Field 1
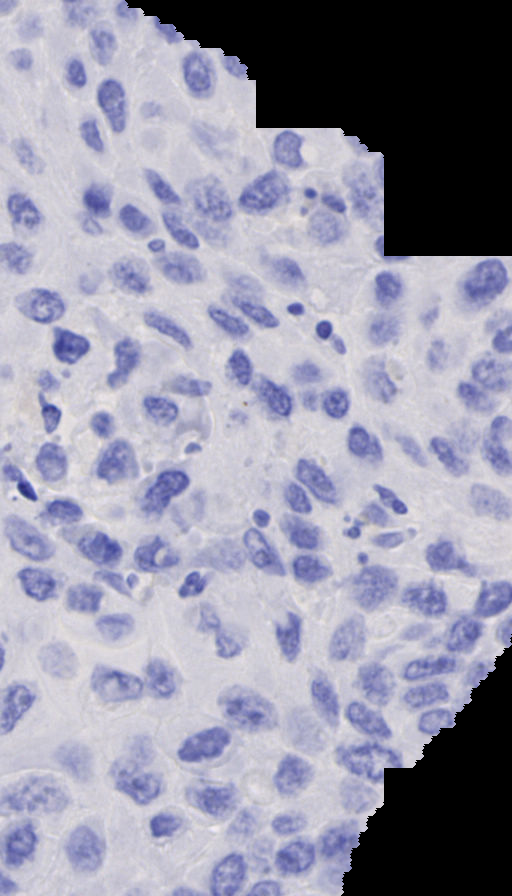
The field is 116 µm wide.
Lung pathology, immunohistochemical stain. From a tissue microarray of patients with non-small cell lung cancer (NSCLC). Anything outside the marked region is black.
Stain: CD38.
{"tissue": "tumor"}
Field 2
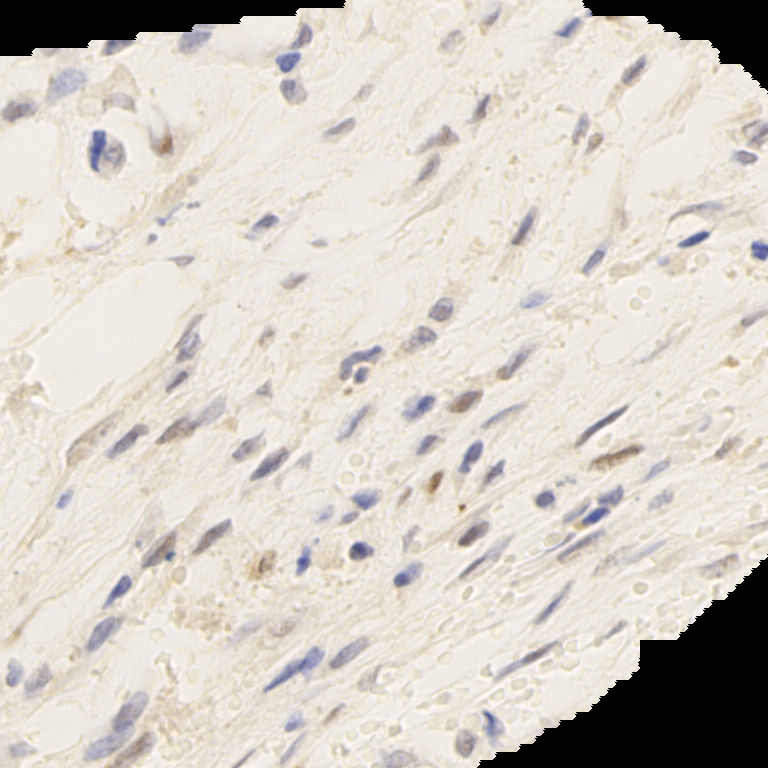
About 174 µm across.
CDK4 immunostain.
{"tissue": "stroma"}
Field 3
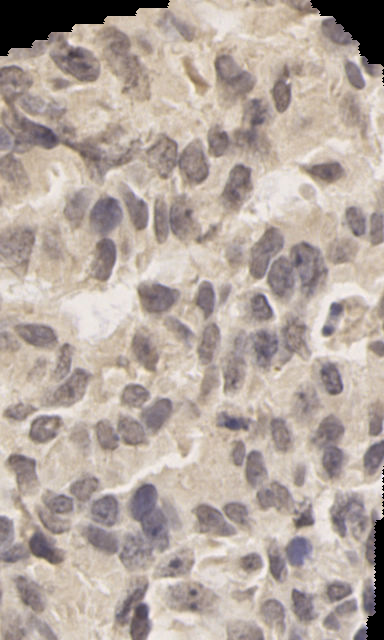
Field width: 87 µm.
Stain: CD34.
{"tissue": "tumor"}